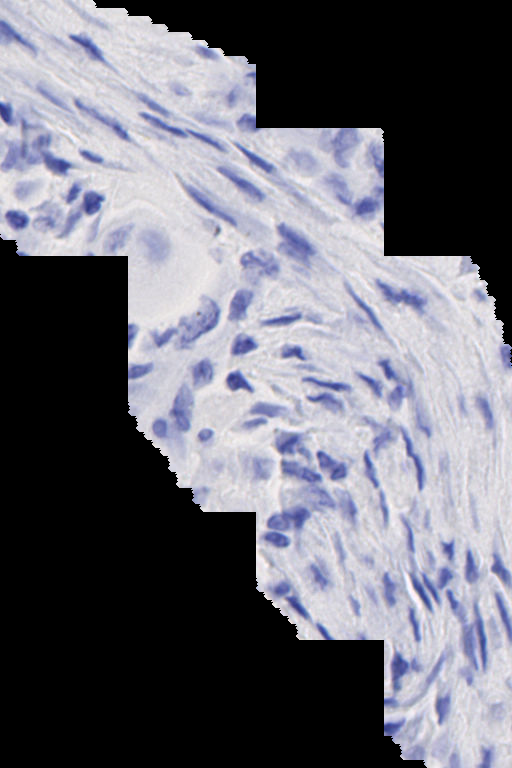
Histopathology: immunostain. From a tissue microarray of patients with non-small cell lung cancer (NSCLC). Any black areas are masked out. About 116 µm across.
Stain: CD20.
Stromal tissue.